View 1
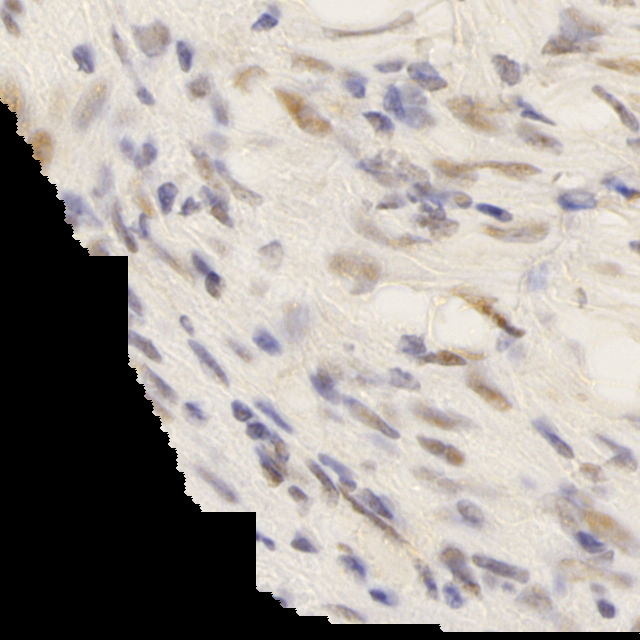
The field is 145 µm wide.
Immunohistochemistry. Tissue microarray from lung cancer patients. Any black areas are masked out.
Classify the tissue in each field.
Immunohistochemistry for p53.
Stromal tissue.
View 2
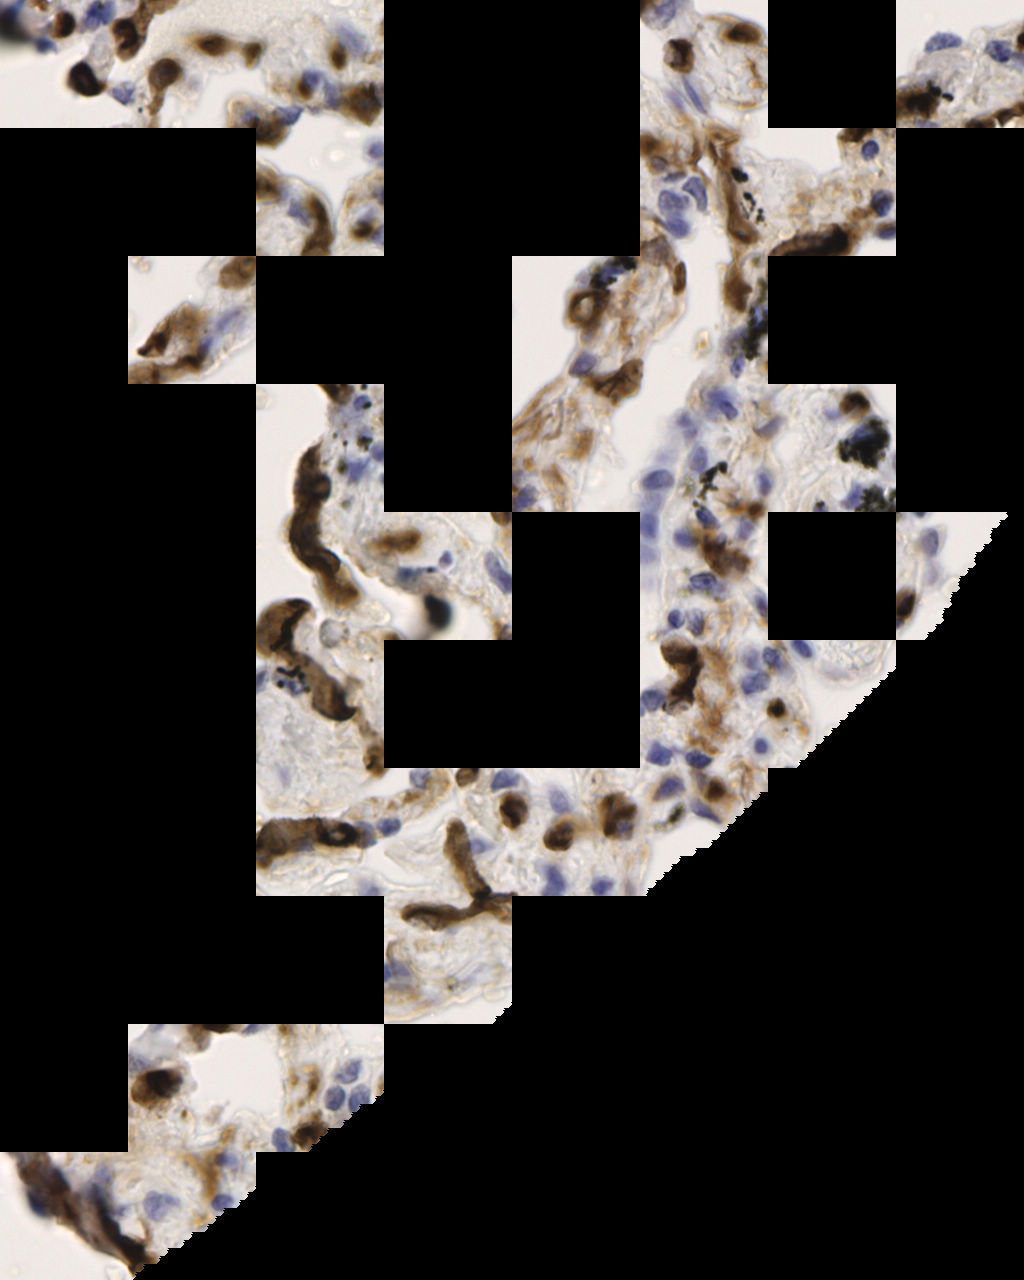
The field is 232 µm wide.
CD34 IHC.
Alveolar tissue.
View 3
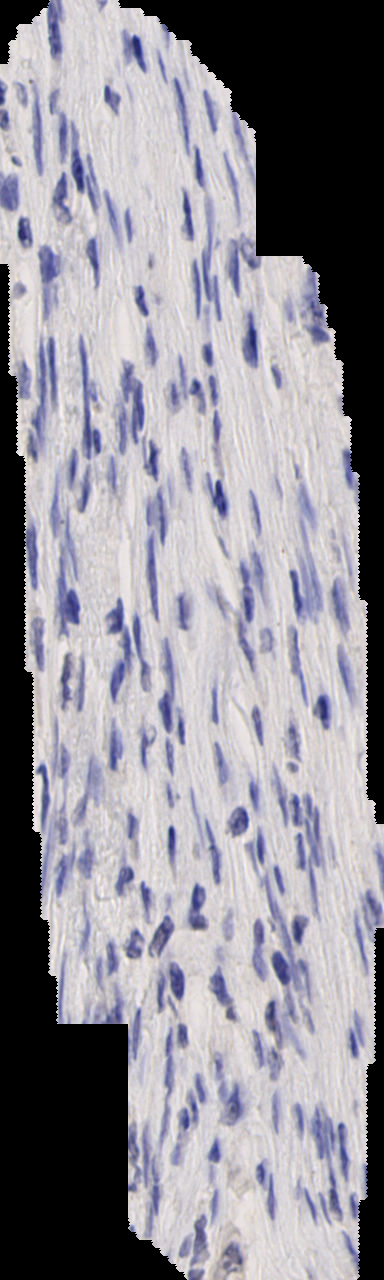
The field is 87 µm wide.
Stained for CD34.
Stromal tissue.